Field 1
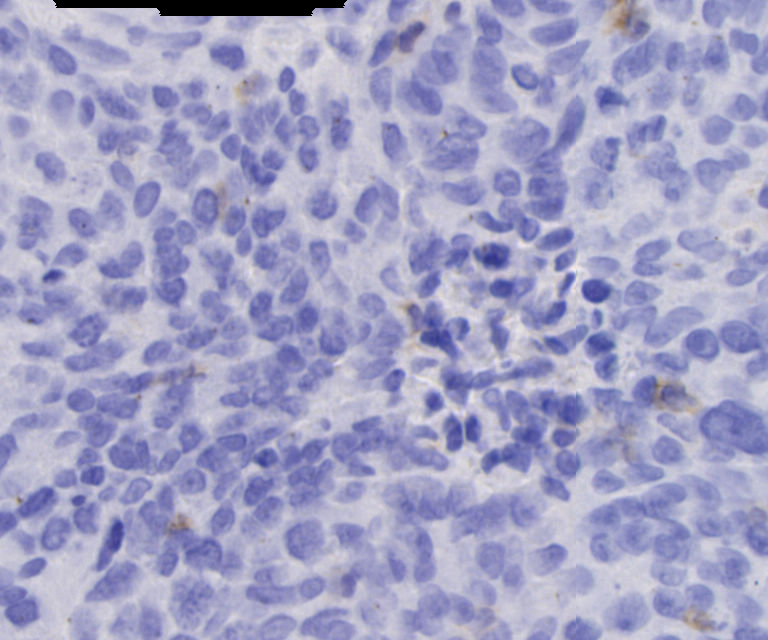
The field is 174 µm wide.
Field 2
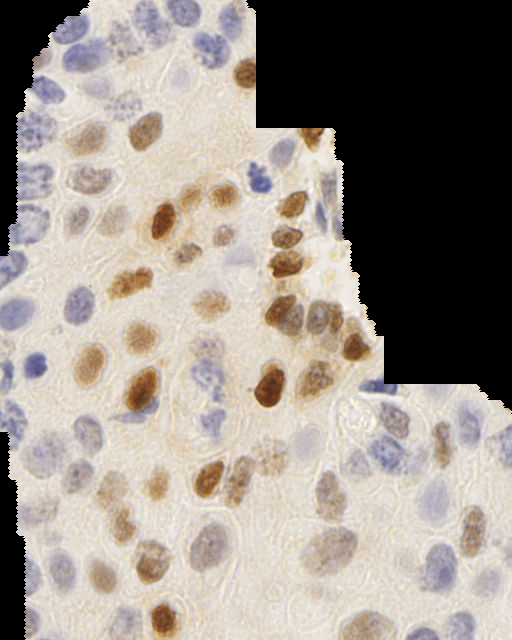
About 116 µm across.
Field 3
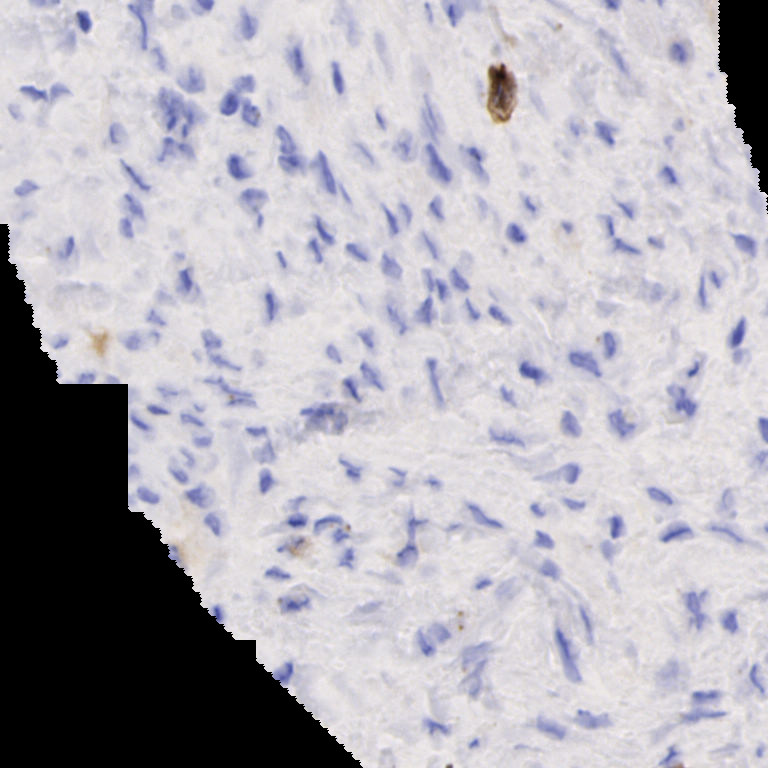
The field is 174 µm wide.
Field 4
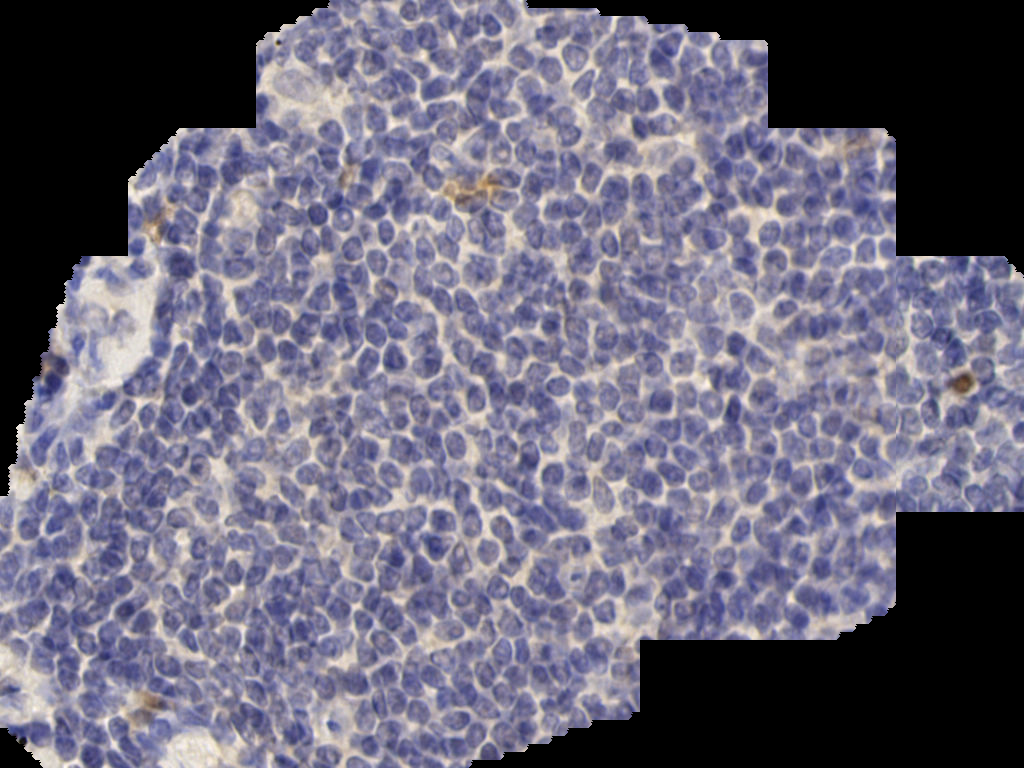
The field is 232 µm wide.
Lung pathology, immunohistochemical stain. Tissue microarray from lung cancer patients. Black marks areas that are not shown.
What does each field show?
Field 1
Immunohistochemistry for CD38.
Tumor cells.
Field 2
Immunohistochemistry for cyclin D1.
Tumor cells.
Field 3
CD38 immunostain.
Stroma.
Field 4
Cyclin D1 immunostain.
Immune cells.